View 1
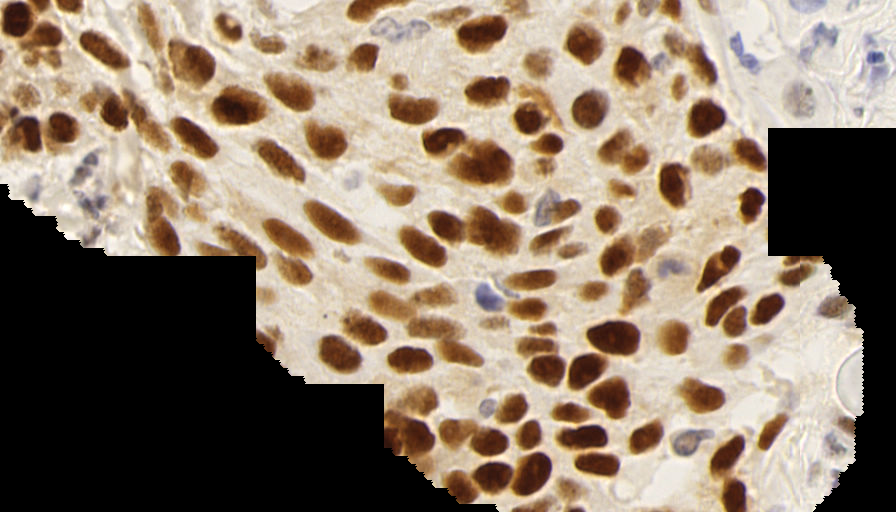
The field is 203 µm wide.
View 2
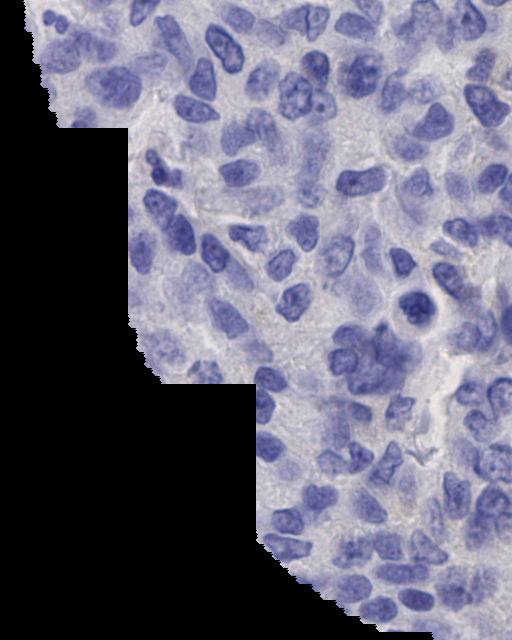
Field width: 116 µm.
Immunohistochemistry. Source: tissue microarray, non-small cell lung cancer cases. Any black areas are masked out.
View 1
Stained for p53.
Predominantly tumor.
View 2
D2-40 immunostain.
Tissue type: tumor.